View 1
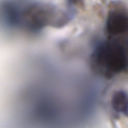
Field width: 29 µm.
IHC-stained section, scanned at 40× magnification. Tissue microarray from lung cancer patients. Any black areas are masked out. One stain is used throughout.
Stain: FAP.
{"tissue": "alveoli"}
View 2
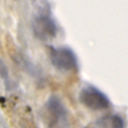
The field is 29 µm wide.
{"tissue": "alveoli"}